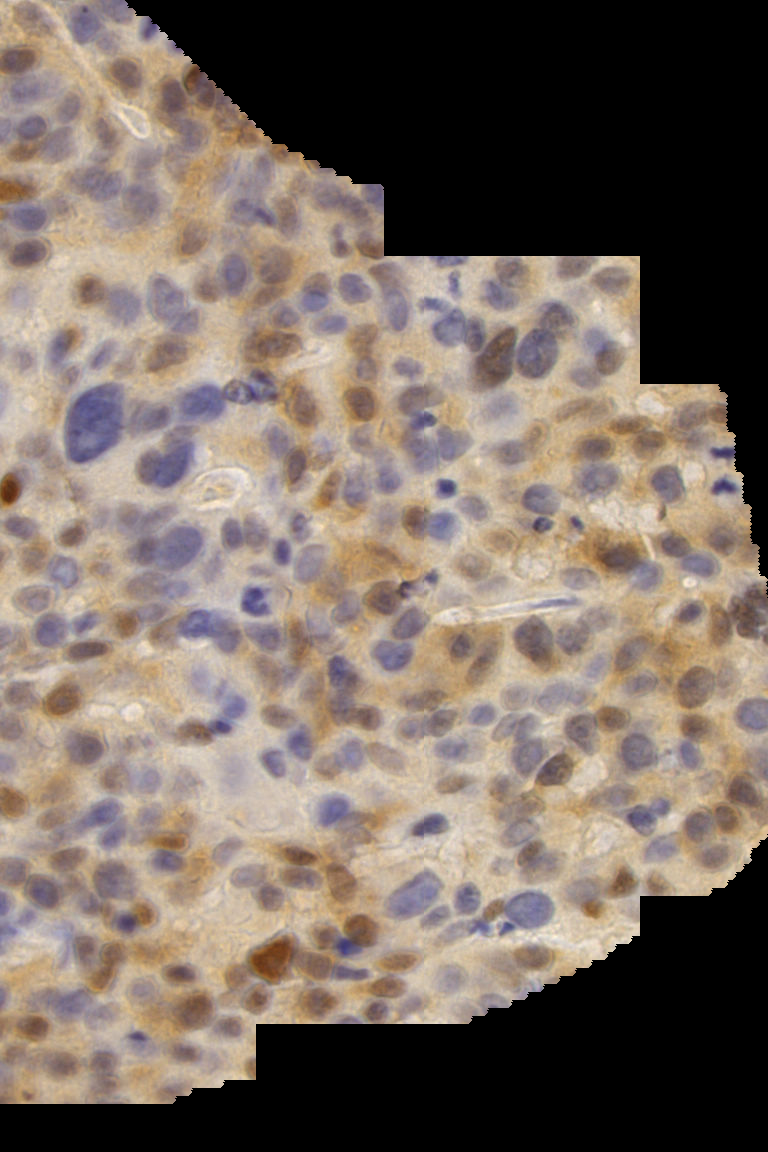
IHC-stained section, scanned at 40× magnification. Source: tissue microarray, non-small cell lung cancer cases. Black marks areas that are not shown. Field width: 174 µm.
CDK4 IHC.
This field shows tumor tissue.